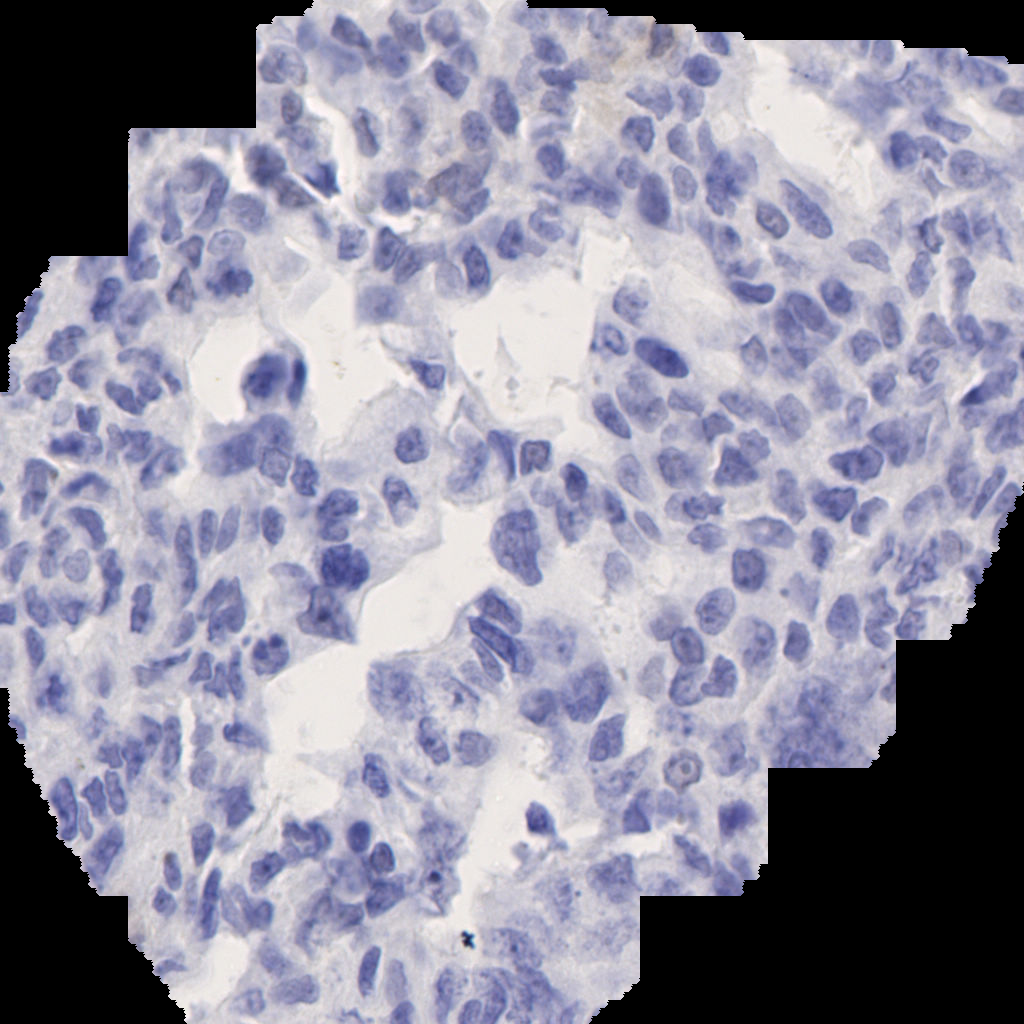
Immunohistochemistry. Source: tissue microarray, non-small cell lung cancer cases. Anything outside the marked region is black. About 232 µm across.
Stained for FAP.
This field shows tumor cells.